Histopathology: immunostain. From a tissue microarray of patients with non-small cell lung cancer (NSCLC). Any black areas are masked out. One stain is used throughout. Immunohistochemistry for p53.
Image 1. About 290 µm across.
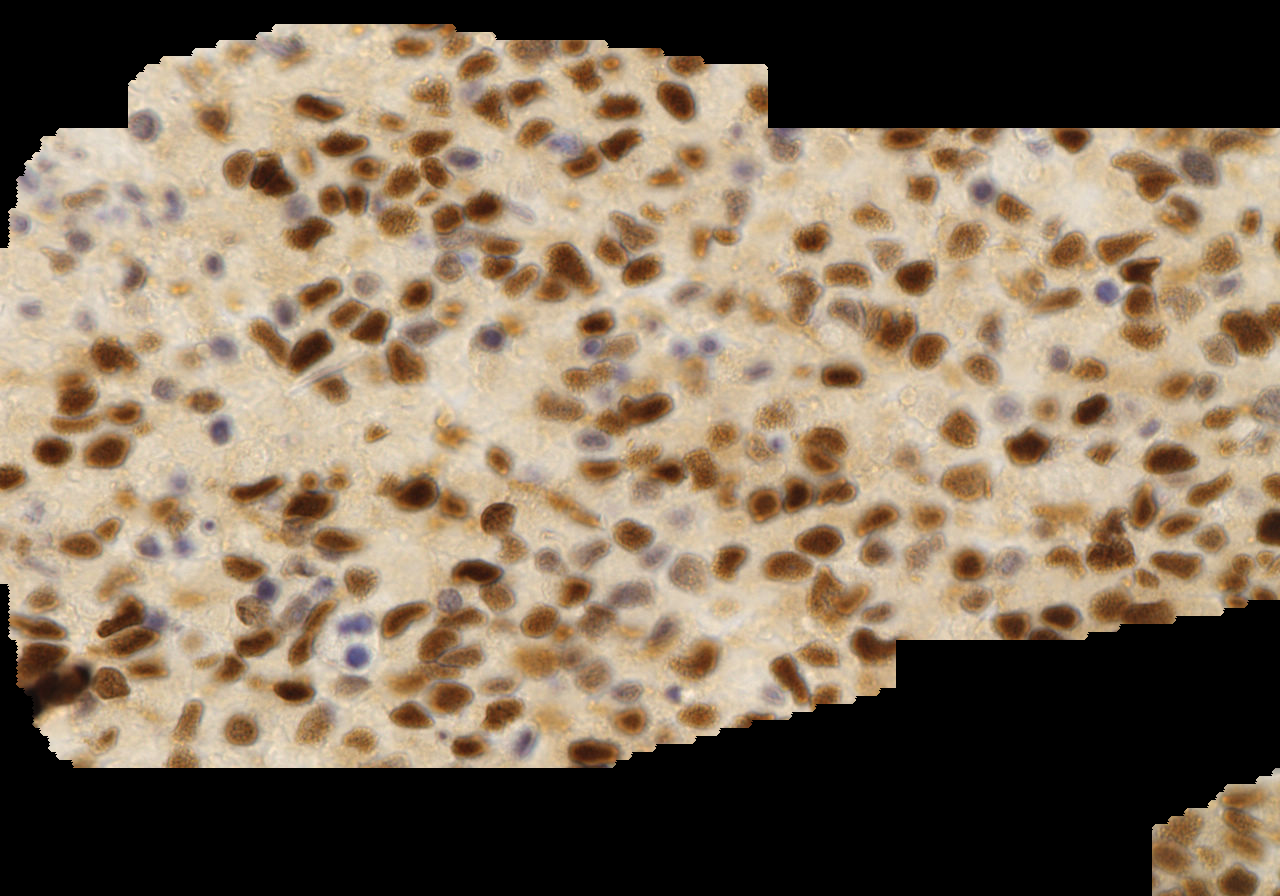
Tumor tissue.
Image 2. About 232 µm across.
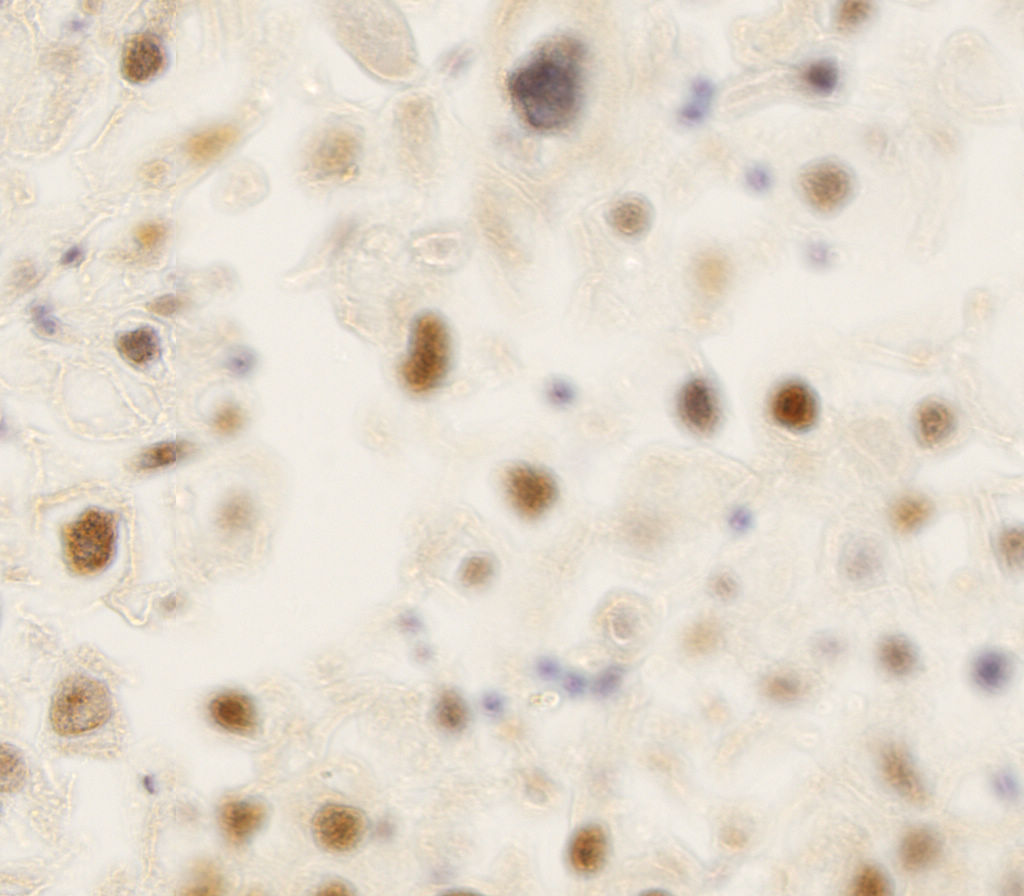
This field shows tumor tissue.
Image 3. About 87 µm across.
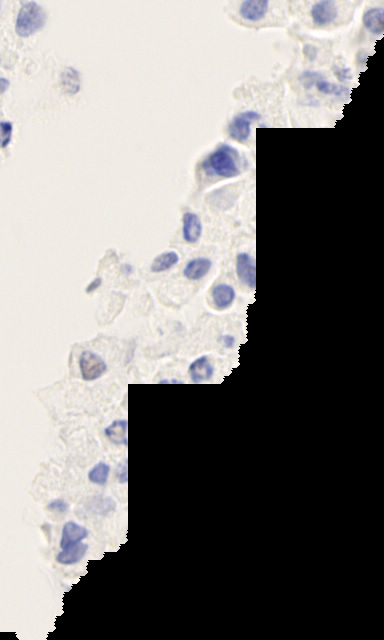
The field consists mainly of stromal tissue.